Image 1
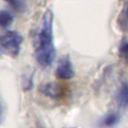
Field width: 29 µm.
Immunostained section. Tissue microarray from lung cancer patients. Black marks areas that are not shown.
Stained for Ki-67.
Tissue type: alveolar tissue.
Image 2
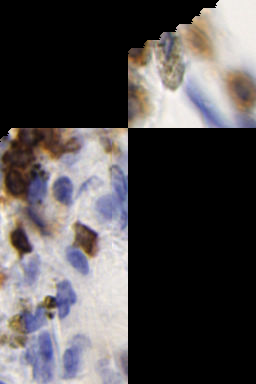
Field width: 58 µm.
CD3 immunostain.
This field shows alveolar tissue.